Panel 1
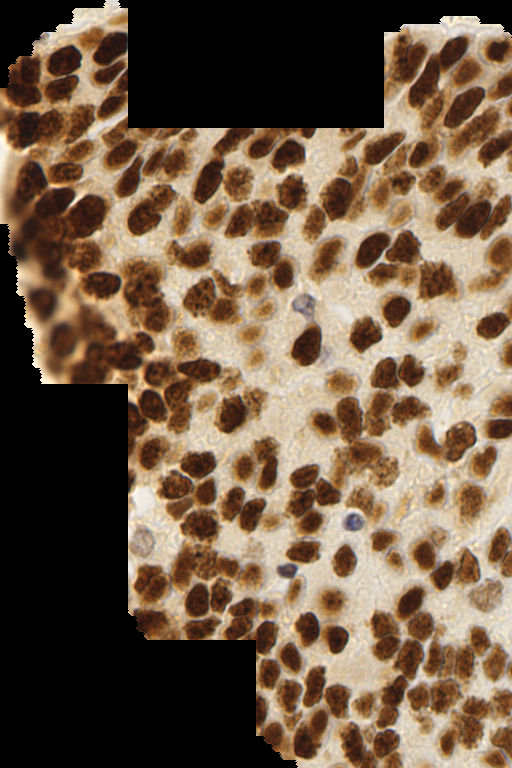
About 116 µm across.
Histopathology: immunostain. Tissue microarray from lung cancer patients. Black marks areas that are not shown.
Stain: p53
Tissue: tumor
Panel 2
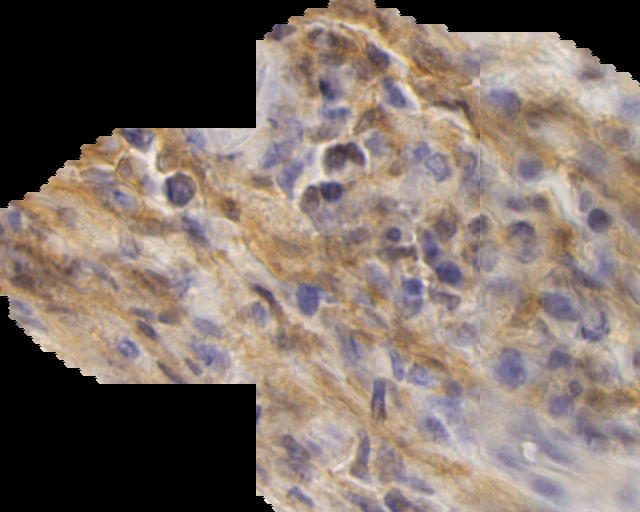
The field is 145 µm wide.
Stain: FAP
Tissue: stroma
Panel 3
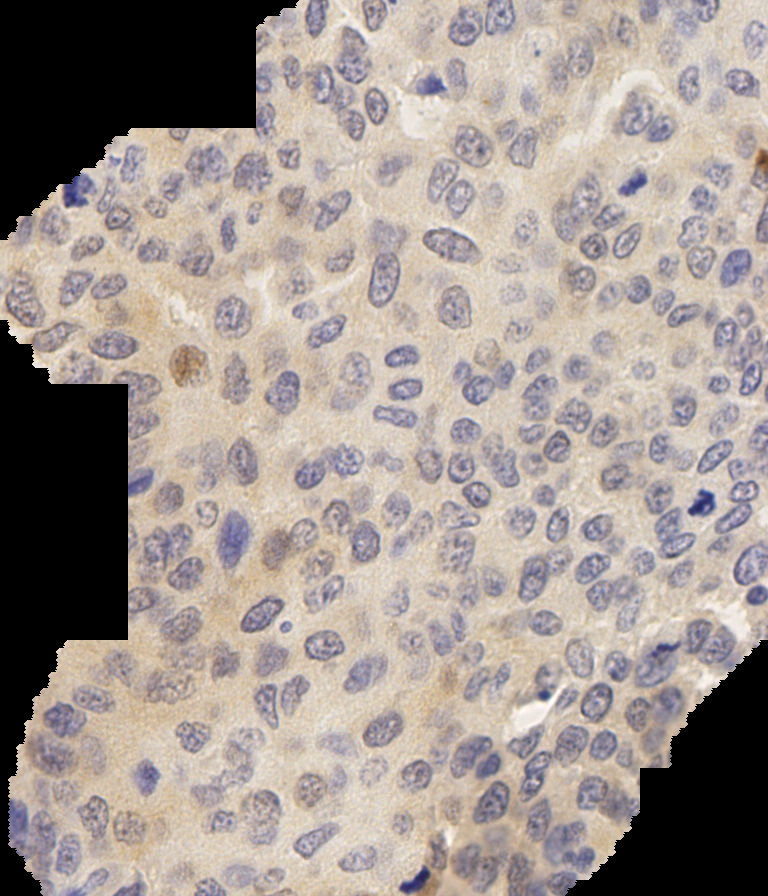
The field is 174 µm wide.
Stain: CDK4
Tissue: tumor